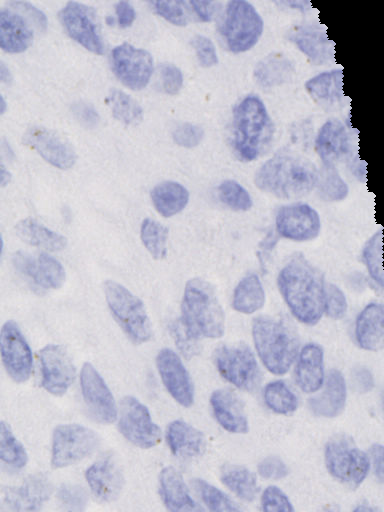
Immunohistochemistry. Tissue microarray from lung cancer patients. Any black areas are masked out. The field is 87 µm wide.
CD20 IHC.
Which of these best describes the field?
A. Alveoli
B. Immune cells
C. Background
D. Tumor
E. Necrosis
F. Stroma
D. Tumor